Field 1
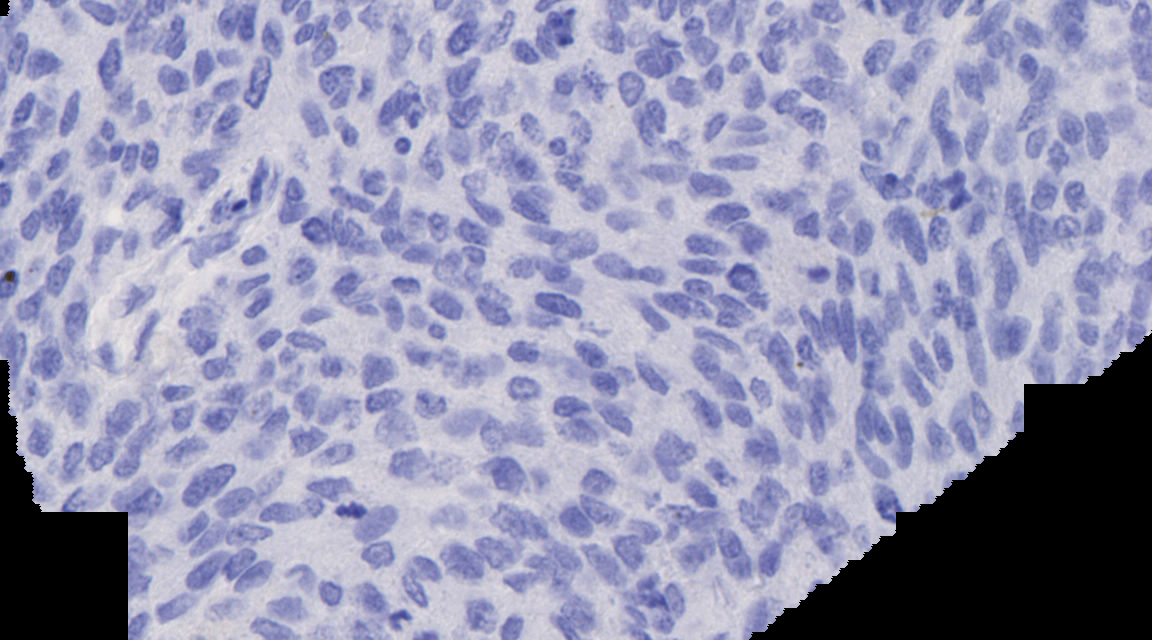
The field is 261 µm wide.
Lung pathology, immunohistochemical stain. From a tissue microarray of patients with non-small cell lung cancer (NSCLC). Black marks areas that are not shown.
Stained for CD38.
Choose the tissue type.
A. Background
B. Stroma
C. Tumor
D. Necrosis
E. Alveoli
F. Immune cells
C. Tumor
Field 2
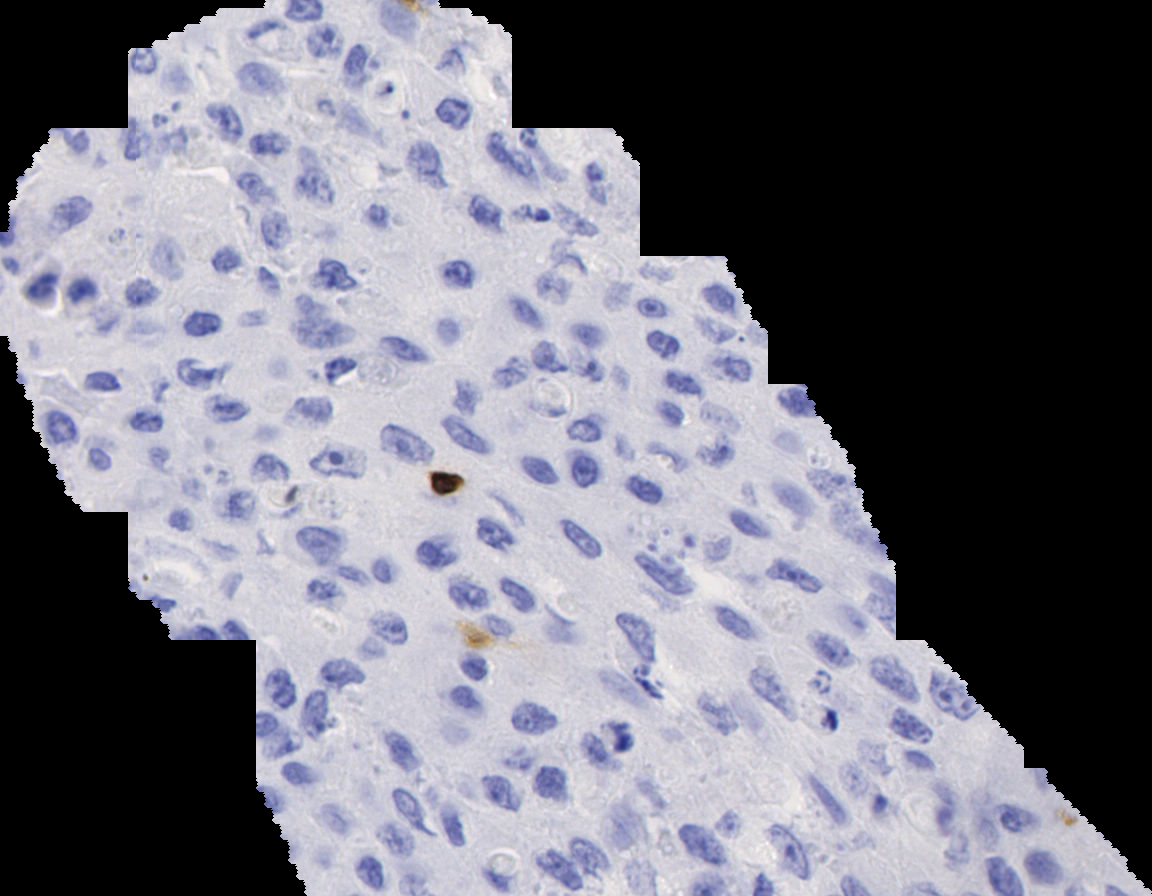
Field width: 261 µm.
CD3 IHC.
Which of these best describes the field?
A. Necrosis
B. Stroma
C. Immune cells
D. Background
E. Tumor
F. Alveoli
E. Tumor